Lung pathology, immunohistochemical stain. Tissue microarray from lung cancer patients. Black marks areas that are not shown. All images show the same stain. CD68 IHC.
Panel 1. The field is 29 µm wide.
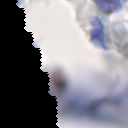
This field shows alveoli.
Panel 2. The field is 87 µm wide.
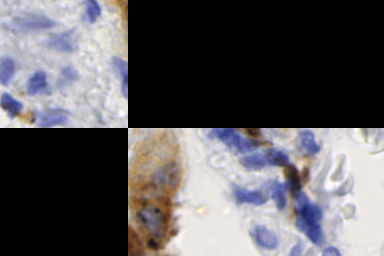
Alveoli.